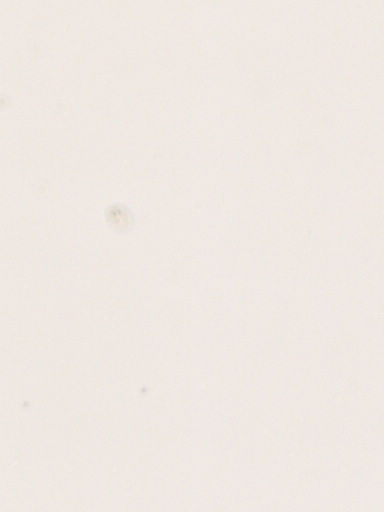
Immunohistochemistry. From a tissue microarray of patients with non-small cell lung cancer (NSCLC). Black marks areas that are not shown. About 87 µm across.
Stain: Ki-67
Tissue: background